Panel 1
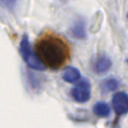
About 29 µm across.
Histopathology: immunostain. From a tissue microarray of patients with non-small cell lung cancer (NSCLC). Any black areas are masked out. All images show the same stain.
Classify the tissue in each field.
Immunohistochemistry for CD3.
Alveoli.
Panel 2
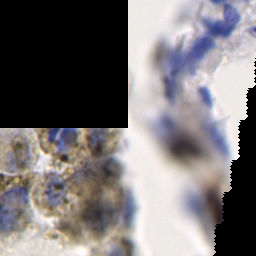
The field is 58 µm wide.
Alveoli.